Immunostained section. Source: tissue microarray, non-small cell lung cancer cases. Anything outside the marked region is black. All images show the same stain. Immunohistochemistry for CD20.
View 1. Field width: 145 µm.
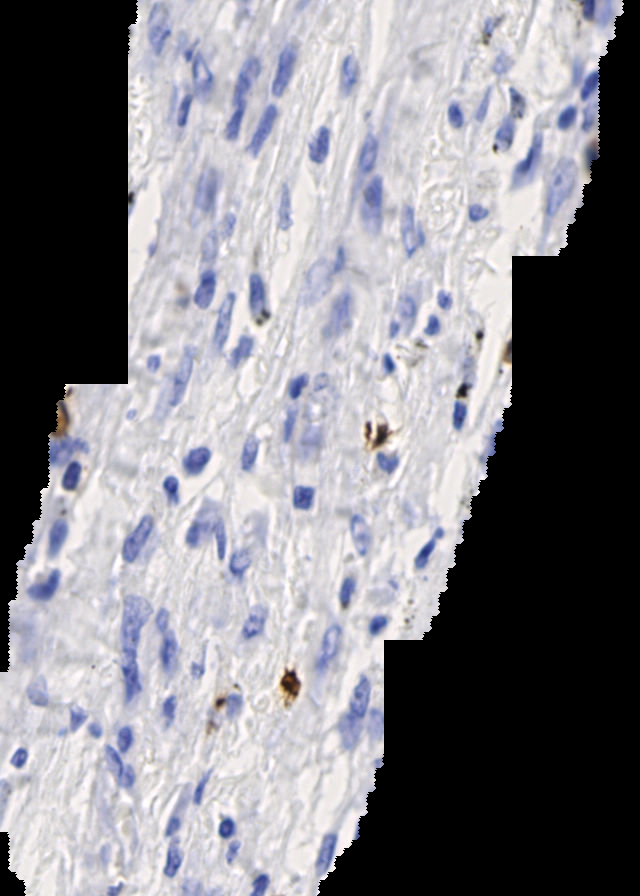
Predominantly stromal tissue.
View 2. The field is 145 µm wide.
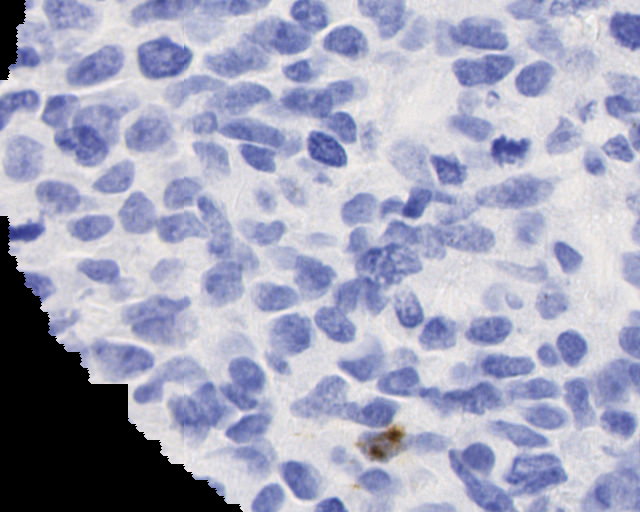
This field shows tumor.
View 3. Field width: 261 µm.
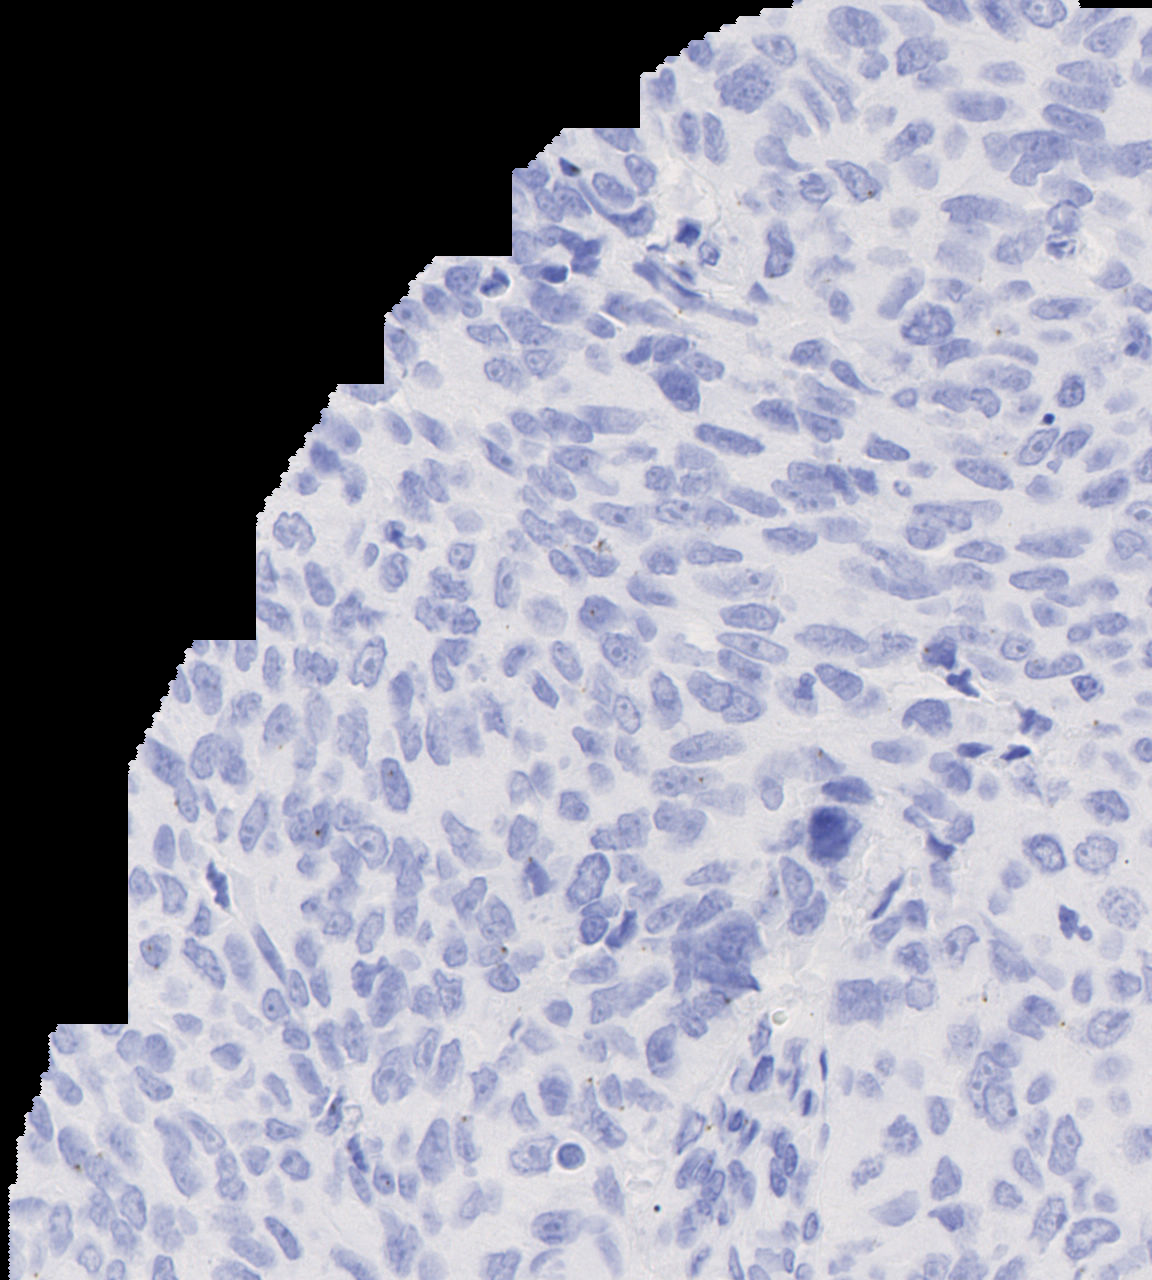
Predominantly tumor.
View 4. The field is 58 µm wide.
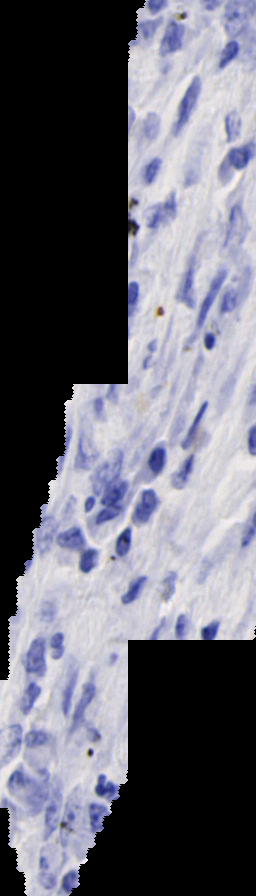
Predominantly stromal tissue.